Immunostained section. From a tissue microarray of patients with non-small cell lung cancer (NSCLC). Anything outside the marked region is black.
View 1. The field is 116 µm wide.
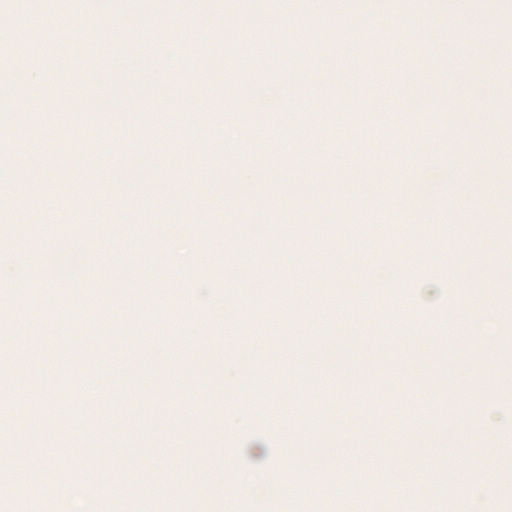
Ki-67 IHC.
Labeled "background".
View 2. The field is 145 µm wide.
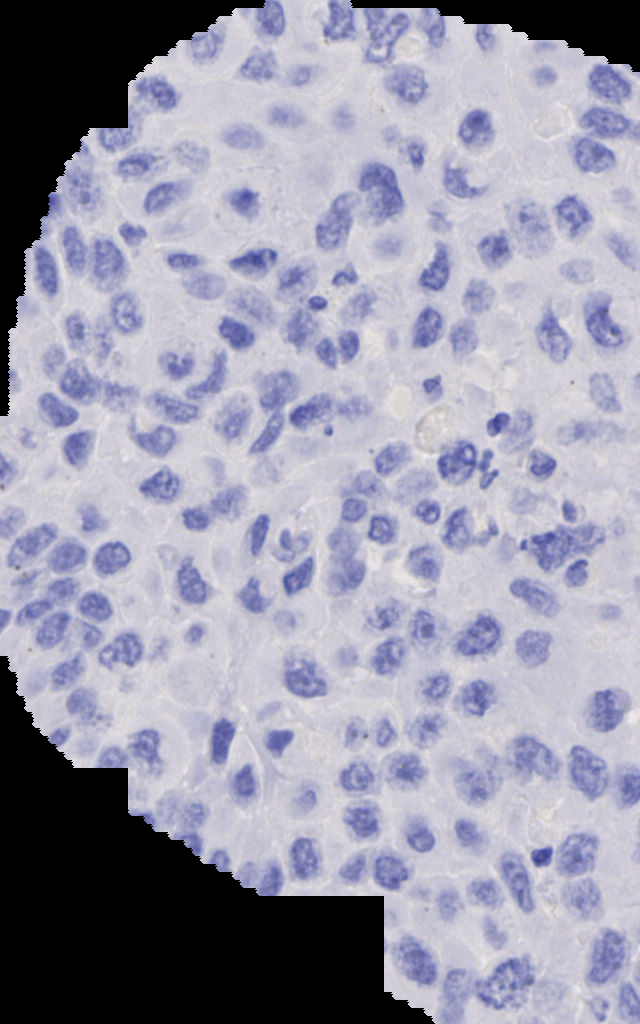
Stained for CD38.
The region was marked as tumor tissue.